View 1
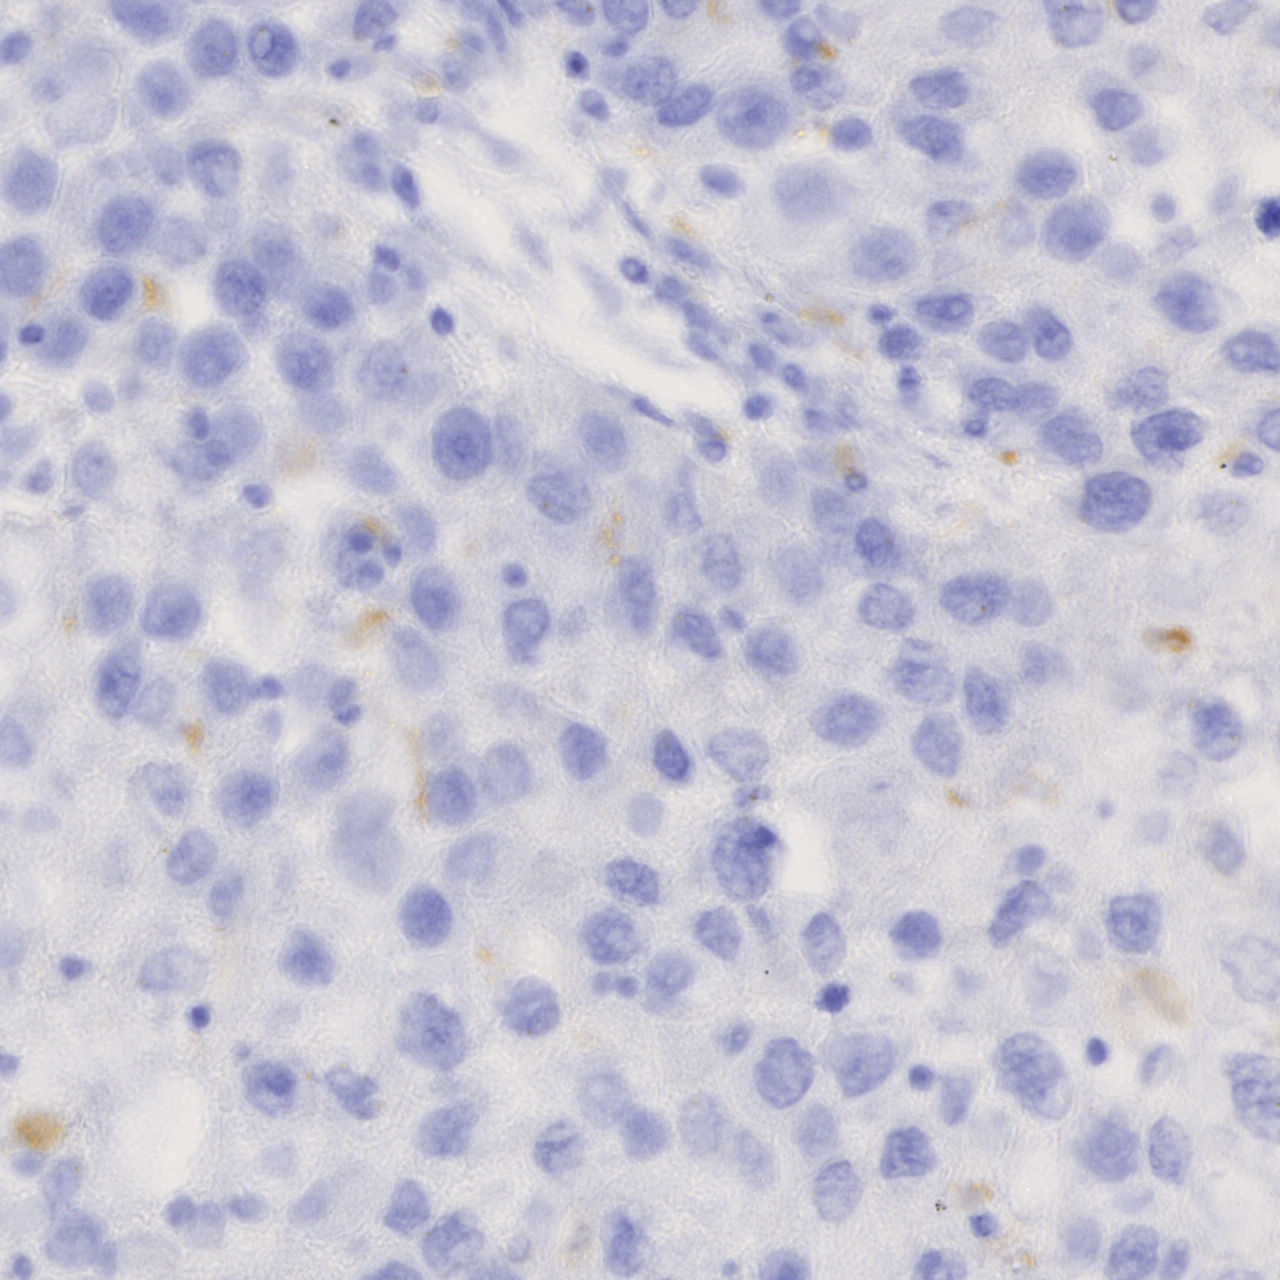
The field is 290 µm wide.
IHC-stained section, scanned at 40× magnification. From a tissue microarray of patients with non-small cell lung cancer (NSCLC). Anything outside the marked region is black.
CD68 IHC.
Tissue type: tumor.
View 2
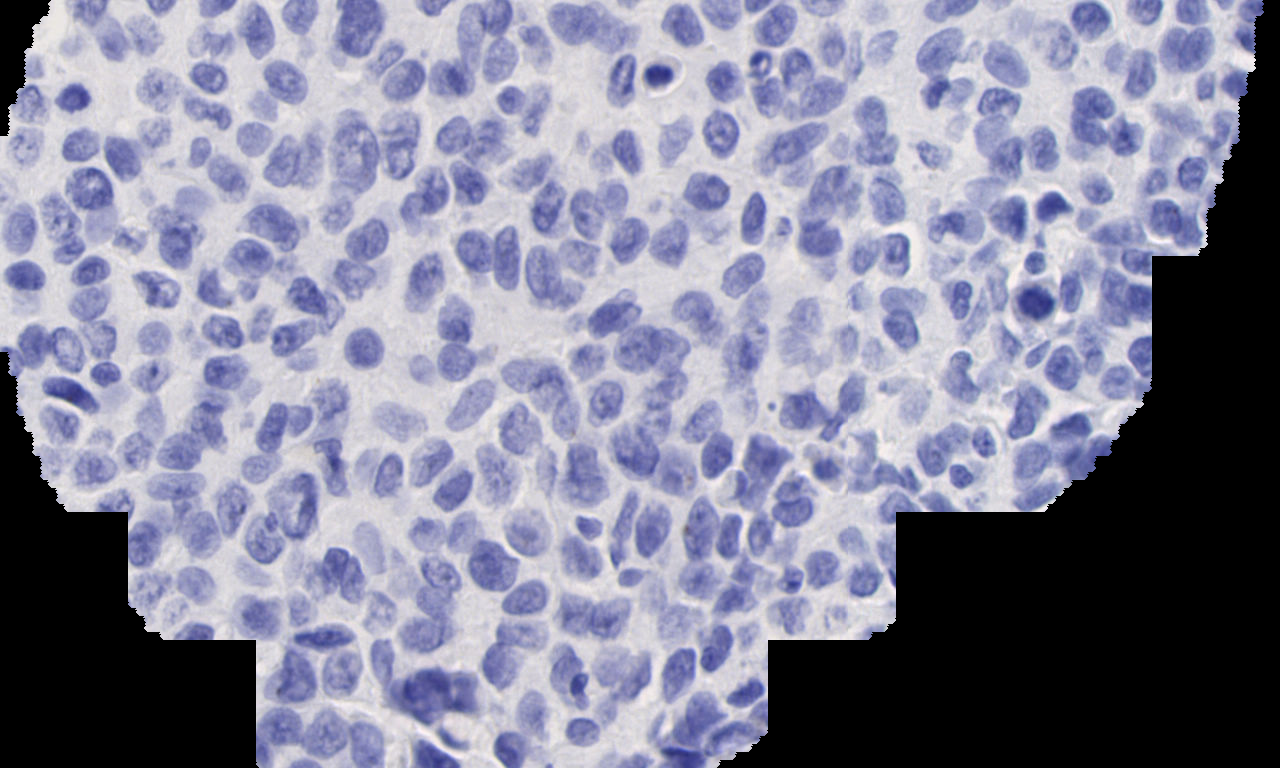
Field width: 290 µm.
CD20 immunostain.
Tumor.